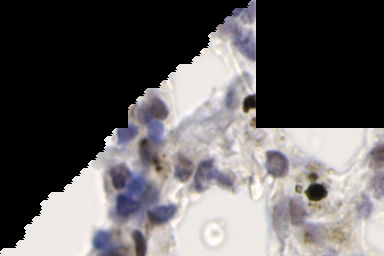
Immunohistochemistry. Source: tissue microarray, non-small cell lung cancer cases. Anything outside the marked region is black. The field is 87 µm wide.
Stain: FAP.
{"tissue": "alveoli"}